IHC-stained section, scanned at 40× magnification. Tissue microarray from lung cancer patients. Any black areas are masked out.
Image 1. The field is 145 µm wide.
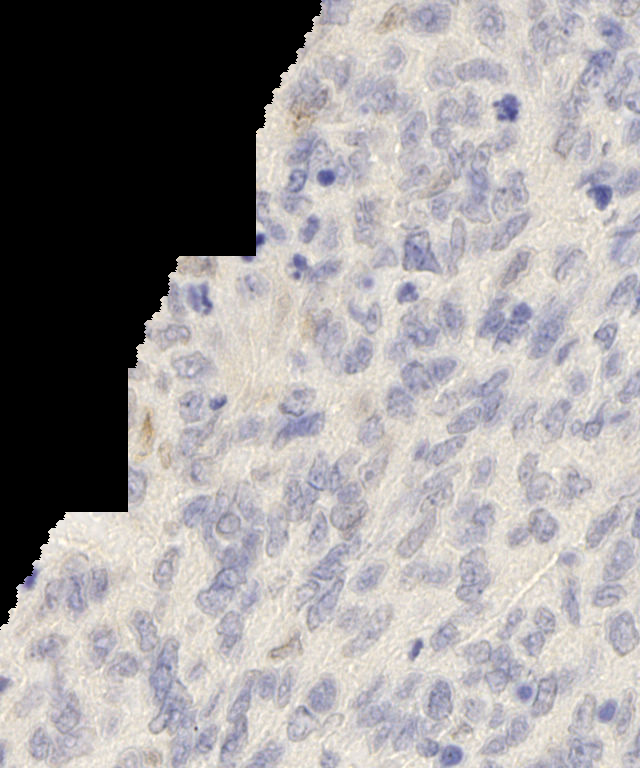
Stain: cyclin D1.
Predominantly tumor tissue.
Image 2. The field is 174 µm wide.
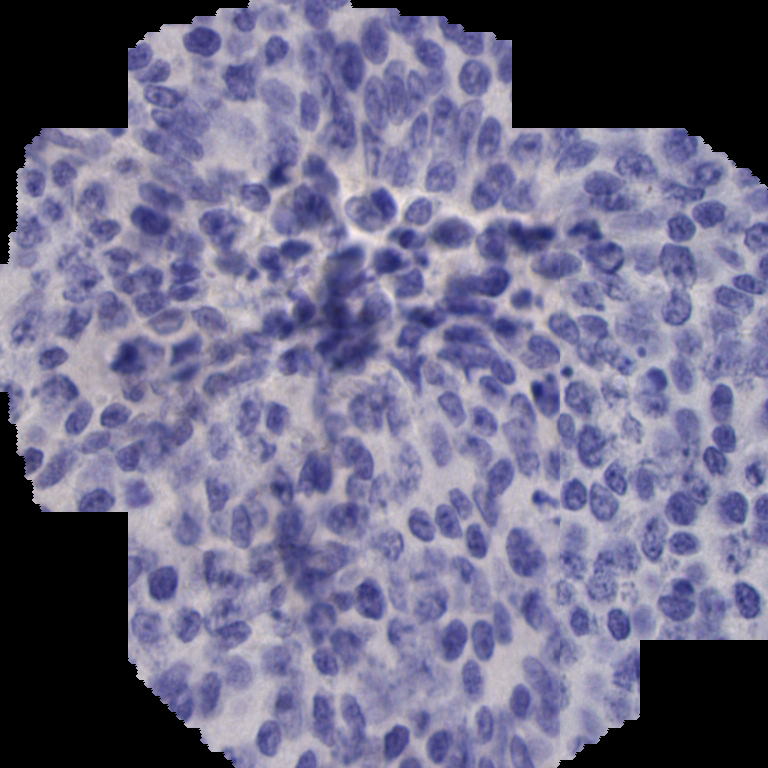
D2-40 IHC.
Tissue type: tumor tissue.
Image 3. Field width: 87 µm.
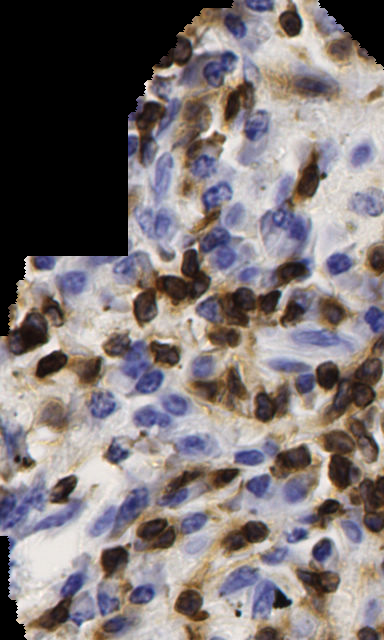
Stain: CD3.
Immune cells.
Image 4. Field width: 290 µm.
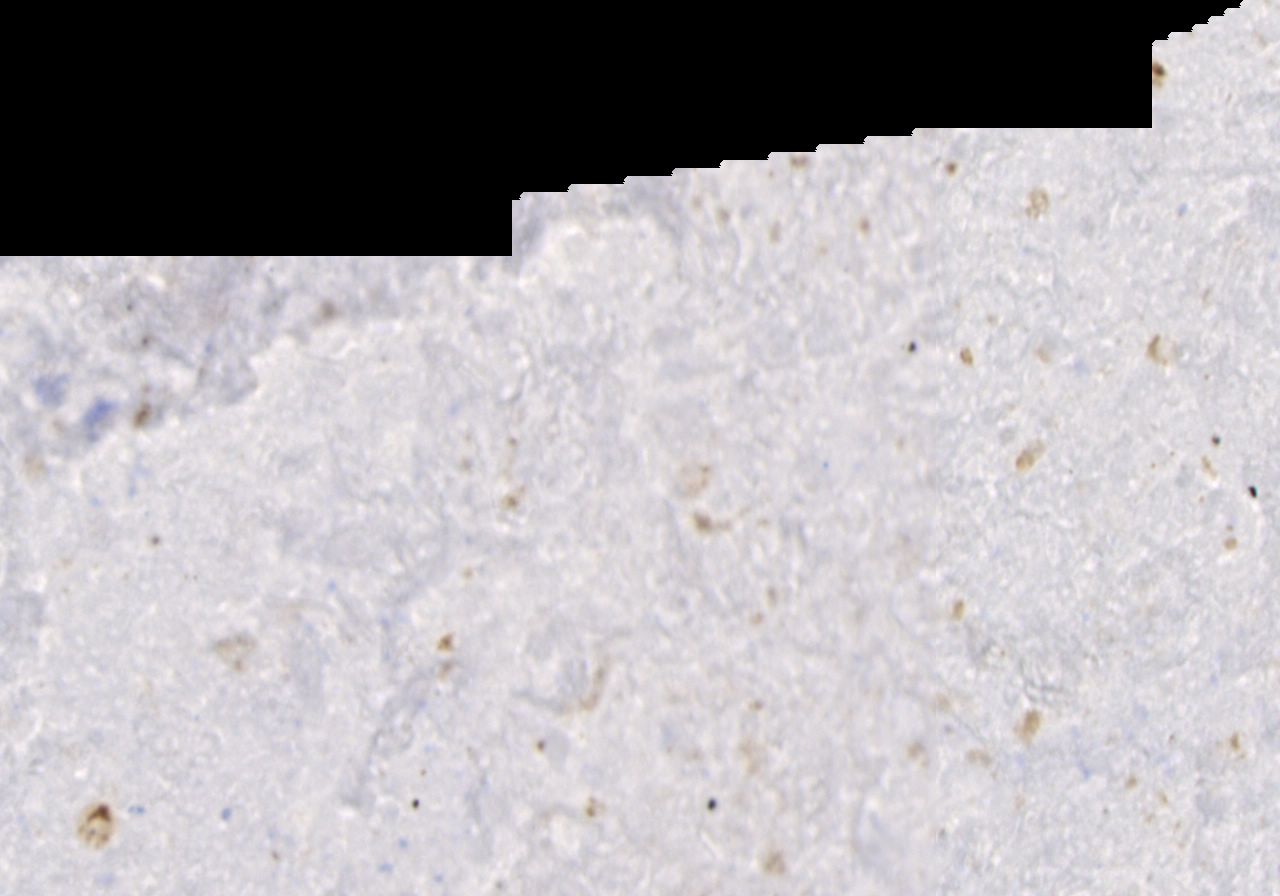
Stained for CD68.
Predominantly necrosis.